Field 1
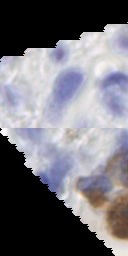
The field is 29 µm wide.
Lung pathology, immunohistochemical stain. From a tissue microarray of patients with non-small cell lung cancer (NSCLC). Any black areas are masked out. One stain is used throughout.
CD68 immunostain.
The region was marked as alveoli.
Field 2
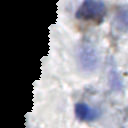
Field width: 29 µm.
Alveoli.